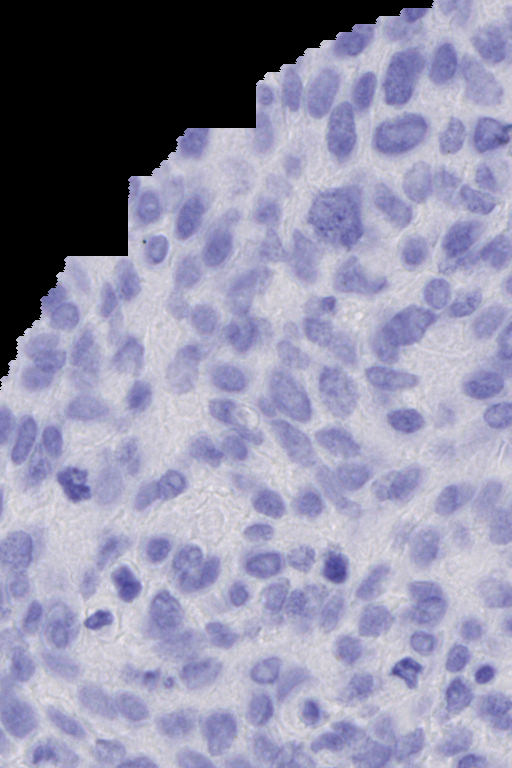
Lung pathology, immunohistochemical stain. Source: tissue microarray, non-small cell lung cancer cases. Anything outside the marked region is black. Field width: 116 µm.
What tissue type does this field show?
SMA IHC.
Tumor.